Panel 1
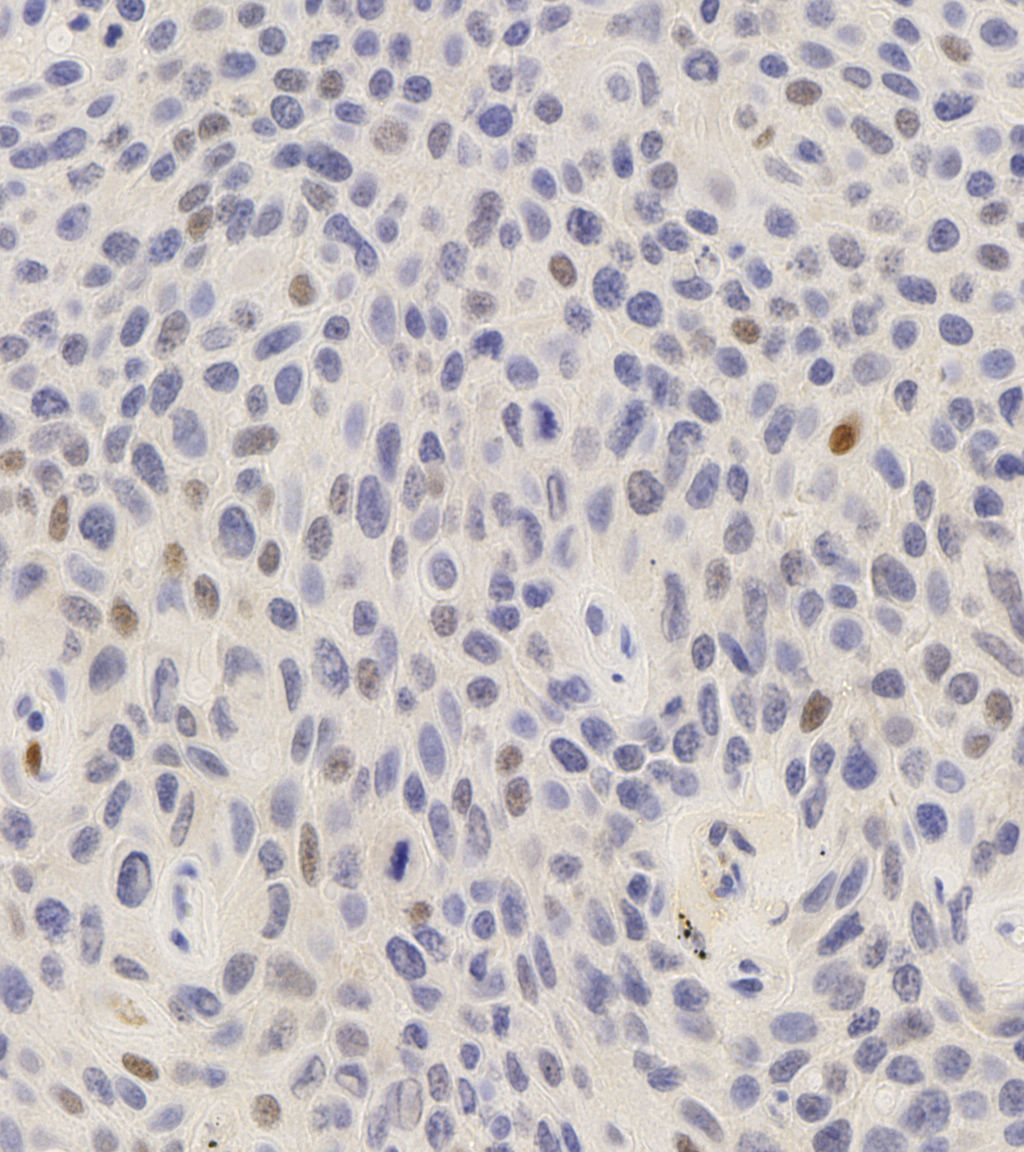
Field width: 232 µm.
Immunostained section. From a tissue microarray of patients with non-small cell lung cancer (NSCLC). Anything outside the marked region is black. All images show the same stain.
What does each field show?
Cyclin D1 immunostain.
Tumor tissue.
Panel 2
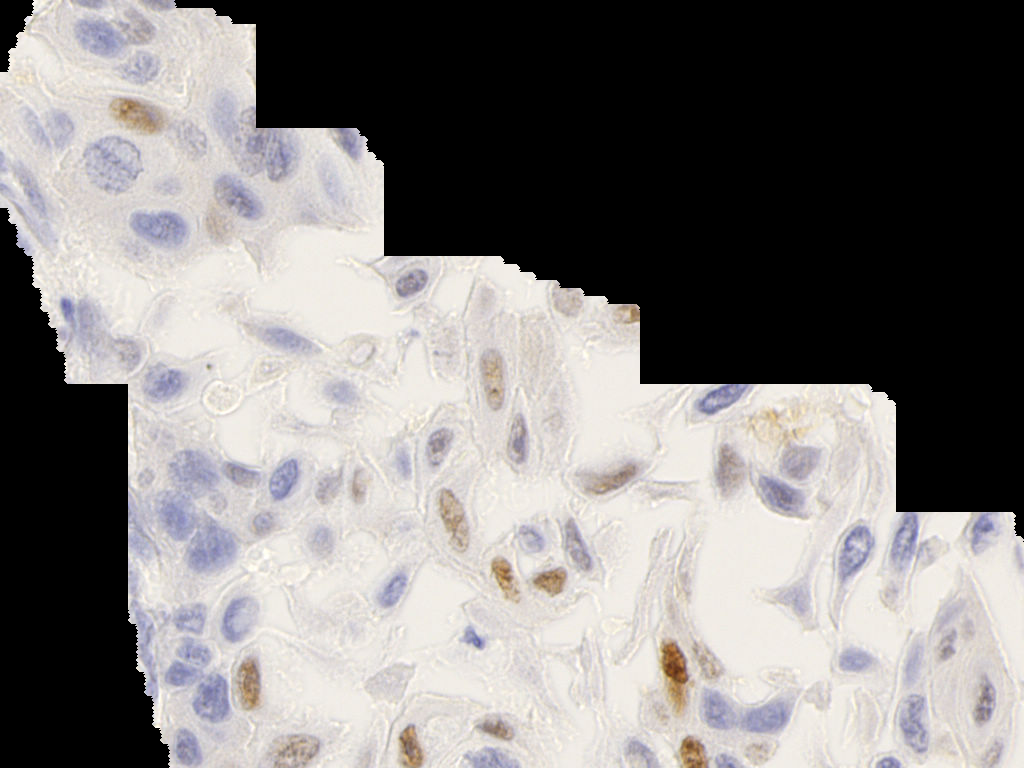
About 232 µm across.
Tumor tissue.
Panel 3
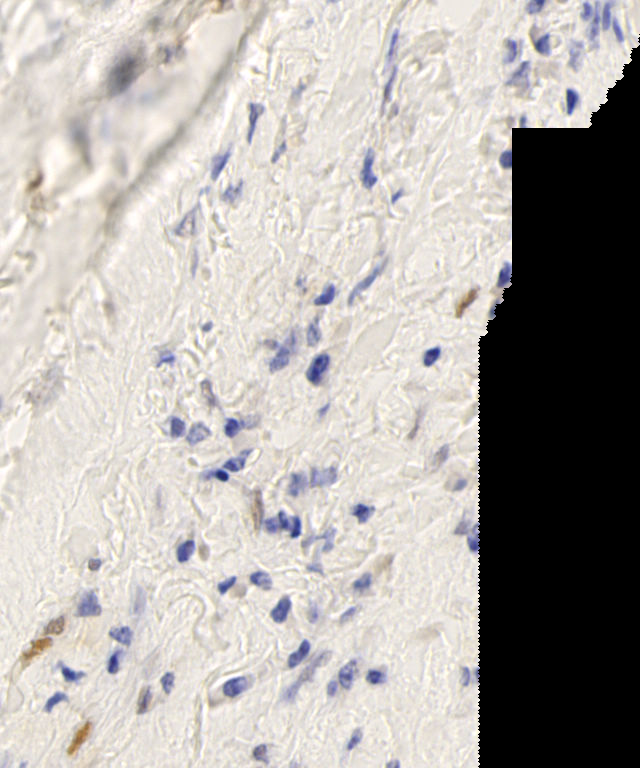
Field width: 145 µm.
Stroma.